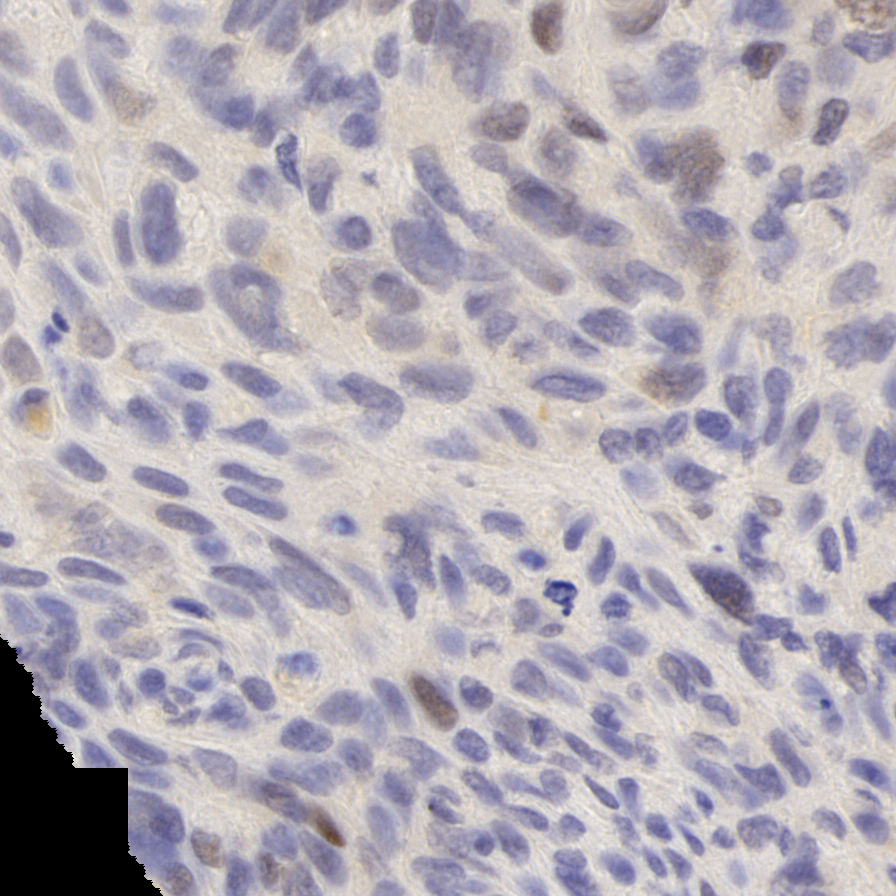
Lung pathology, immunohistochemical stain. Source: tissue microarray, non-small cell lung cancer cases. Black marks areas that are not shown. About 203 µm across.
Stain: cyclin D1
Tissue: tumor